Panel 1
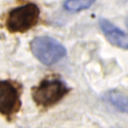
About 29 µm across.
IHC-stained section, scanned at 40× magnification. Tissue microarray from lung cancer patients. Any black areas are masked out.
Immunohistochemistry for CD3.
The field consists mainly of alveolar tissue.
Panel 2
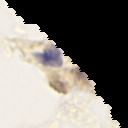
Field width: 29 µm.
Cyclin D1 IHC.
Alveolar tissue.